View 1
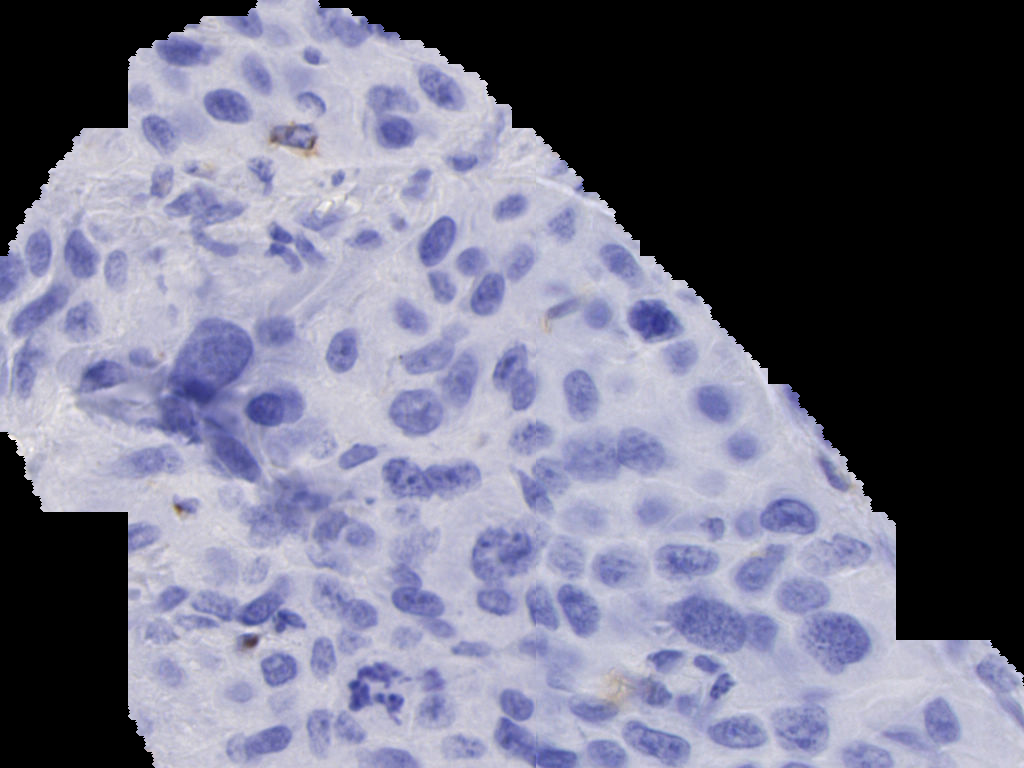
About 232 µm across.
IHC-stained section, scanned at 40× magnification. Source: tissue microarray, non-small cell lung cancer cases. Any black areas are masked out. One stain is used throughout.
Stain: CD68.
{"tissue": "tumor"}
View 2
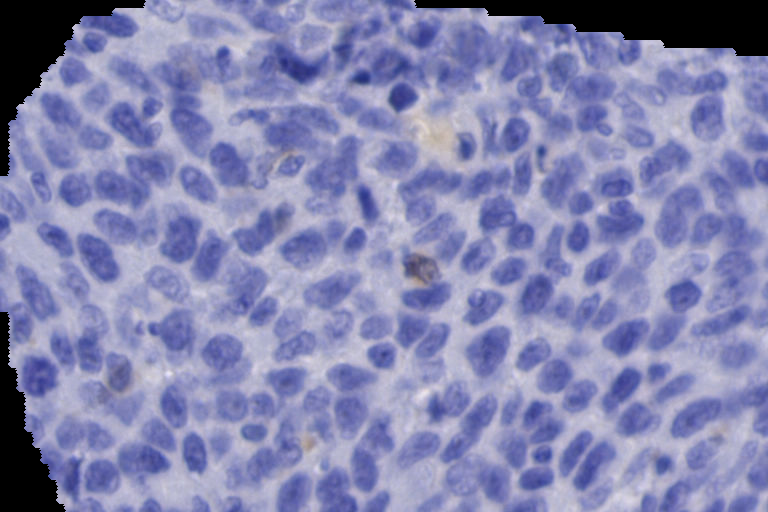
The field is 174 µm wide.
{"tissue": "tumor"}
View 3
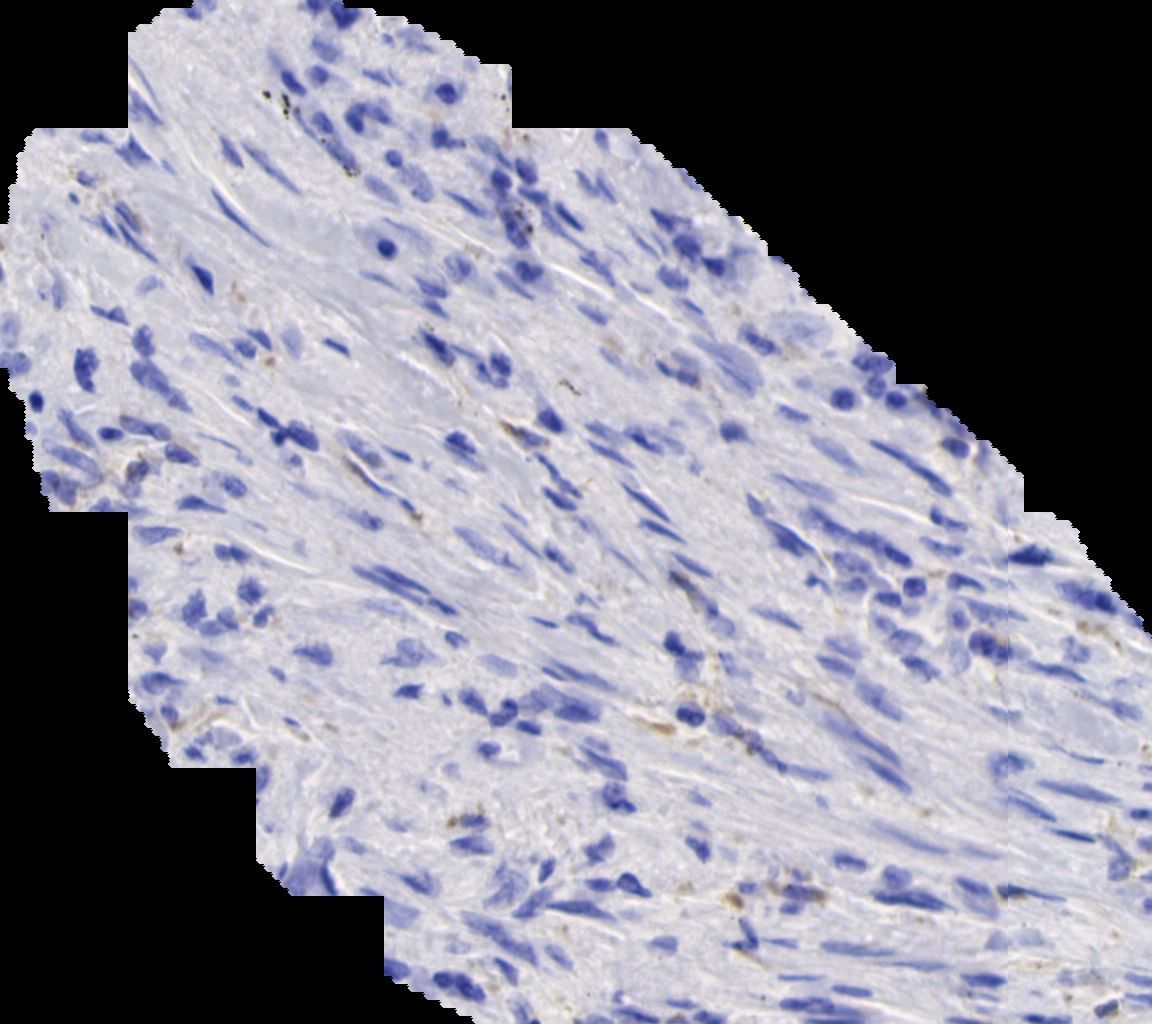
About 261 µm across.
{"tissue": "stroma"}